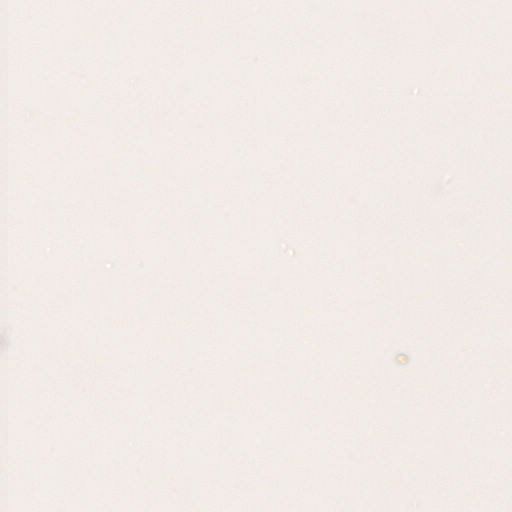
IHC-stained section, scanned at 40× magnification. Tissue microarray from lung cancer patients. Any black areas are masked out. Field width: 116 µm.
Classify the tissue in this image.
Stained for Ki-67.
Background.